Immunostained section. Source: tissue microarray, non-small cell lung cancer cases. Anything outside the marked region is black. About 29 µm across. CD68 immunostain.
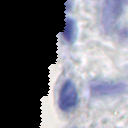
Tissue: alveoli